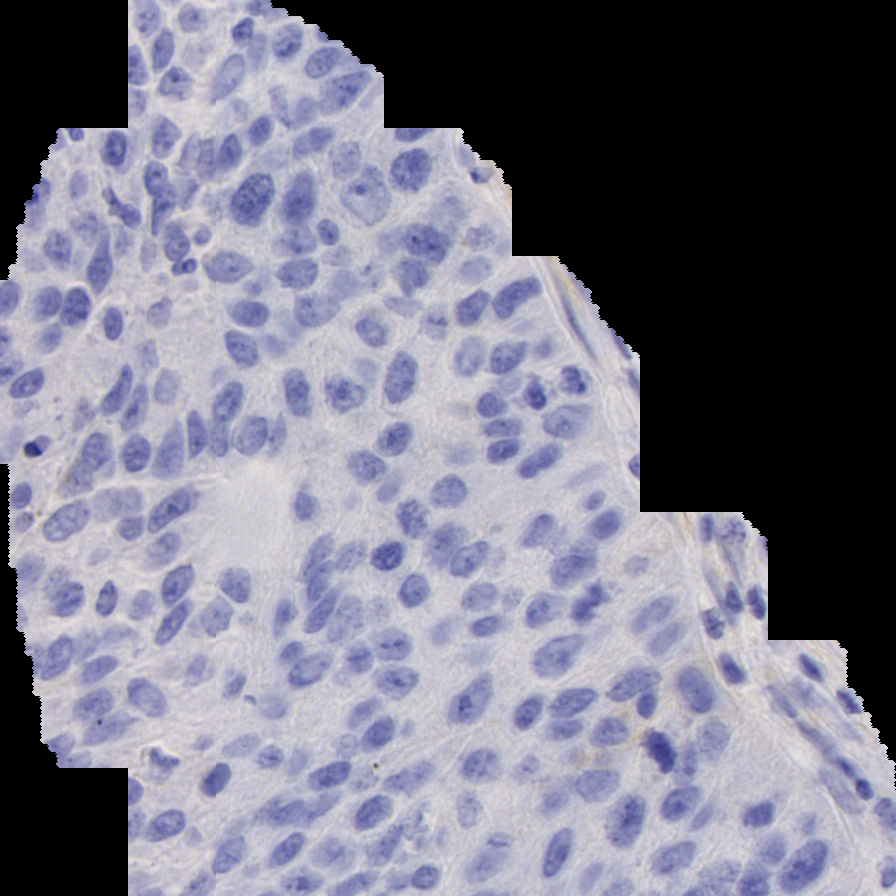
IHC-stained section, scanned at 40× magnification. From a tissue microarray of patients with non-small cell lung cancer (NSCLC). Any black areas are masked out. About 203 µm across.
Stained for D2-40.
{"tissue": "tumor"}